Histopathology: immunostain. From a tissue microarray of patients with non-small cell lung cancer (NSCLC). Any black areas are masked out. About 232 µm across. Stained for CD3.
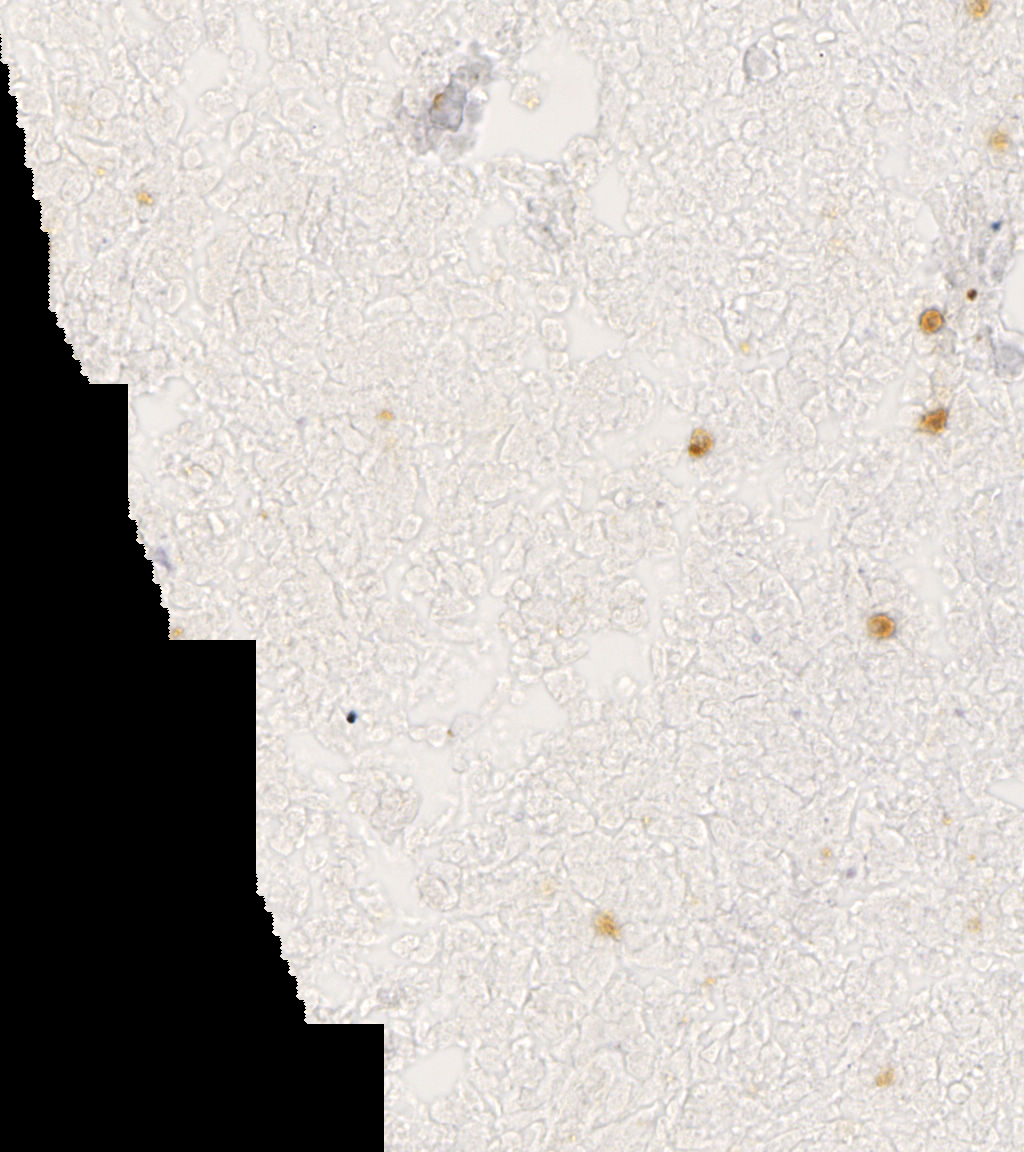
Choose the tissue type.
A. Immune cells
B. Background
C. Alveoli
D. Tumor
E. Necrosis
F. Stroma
E. Necrosis